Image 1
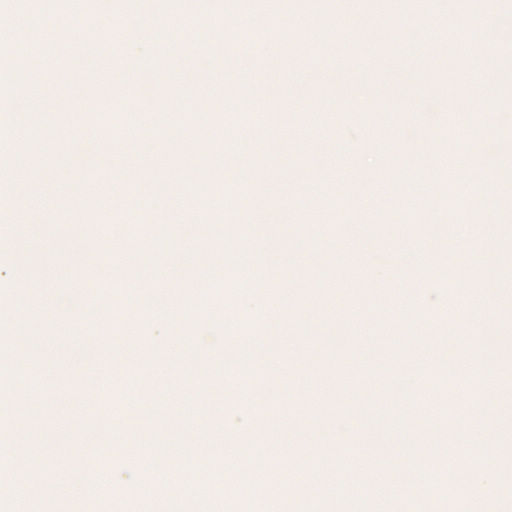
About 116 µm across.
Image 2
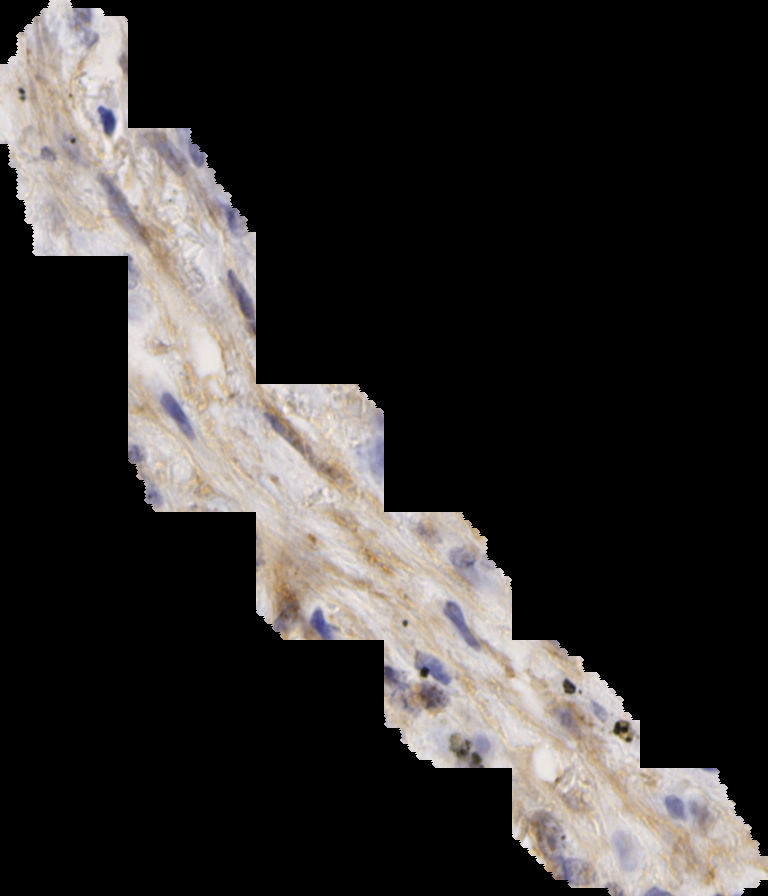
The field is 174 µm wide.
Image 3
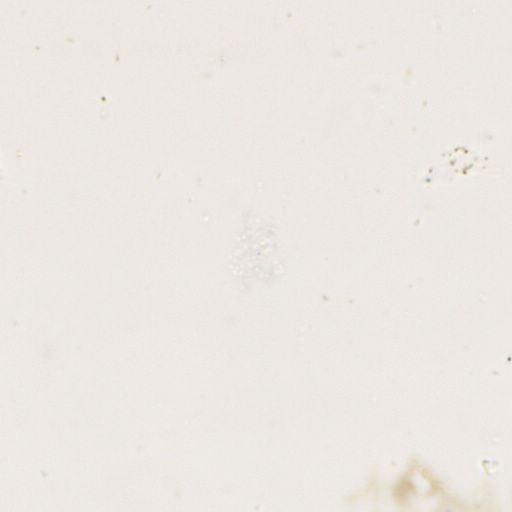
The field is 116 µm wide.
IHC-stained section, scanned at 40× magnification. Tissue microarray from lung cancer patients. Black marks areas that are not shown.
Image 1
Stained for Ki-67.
Labeled "background".
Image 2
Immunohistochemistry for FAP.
The region was marked as stromal tissue.
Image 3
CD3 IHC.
Background.